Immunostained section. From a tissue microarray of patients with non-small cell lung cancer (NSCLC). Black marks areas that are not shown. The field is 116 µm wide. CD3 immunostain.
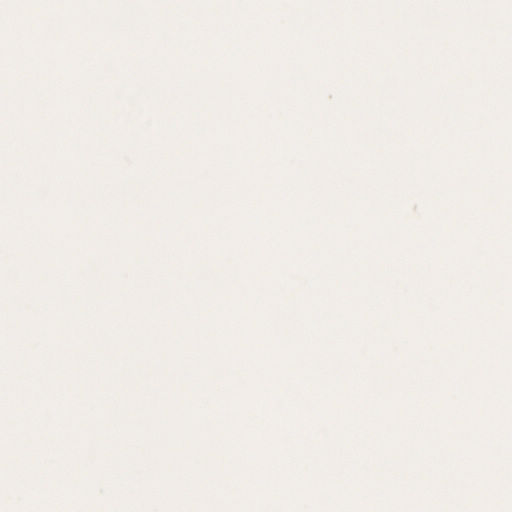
Labeled "background".